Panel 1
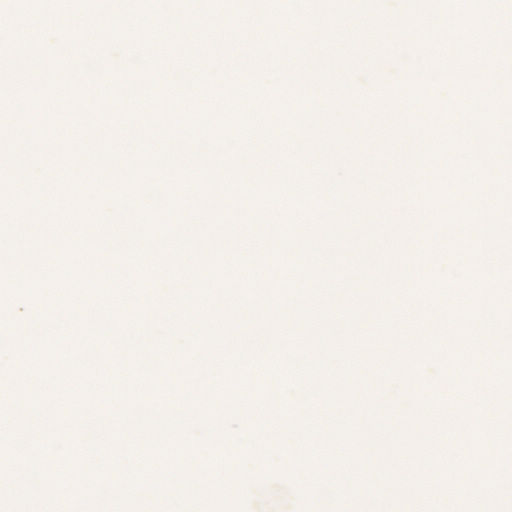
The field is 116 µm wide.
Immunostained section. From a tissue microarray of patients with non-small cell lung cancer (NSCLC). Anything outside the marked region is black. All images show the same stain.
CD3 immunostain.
Background.
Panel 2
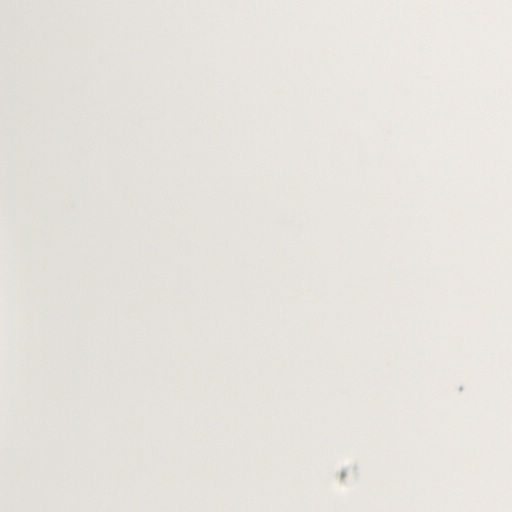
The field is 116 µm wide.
Labeled "background".
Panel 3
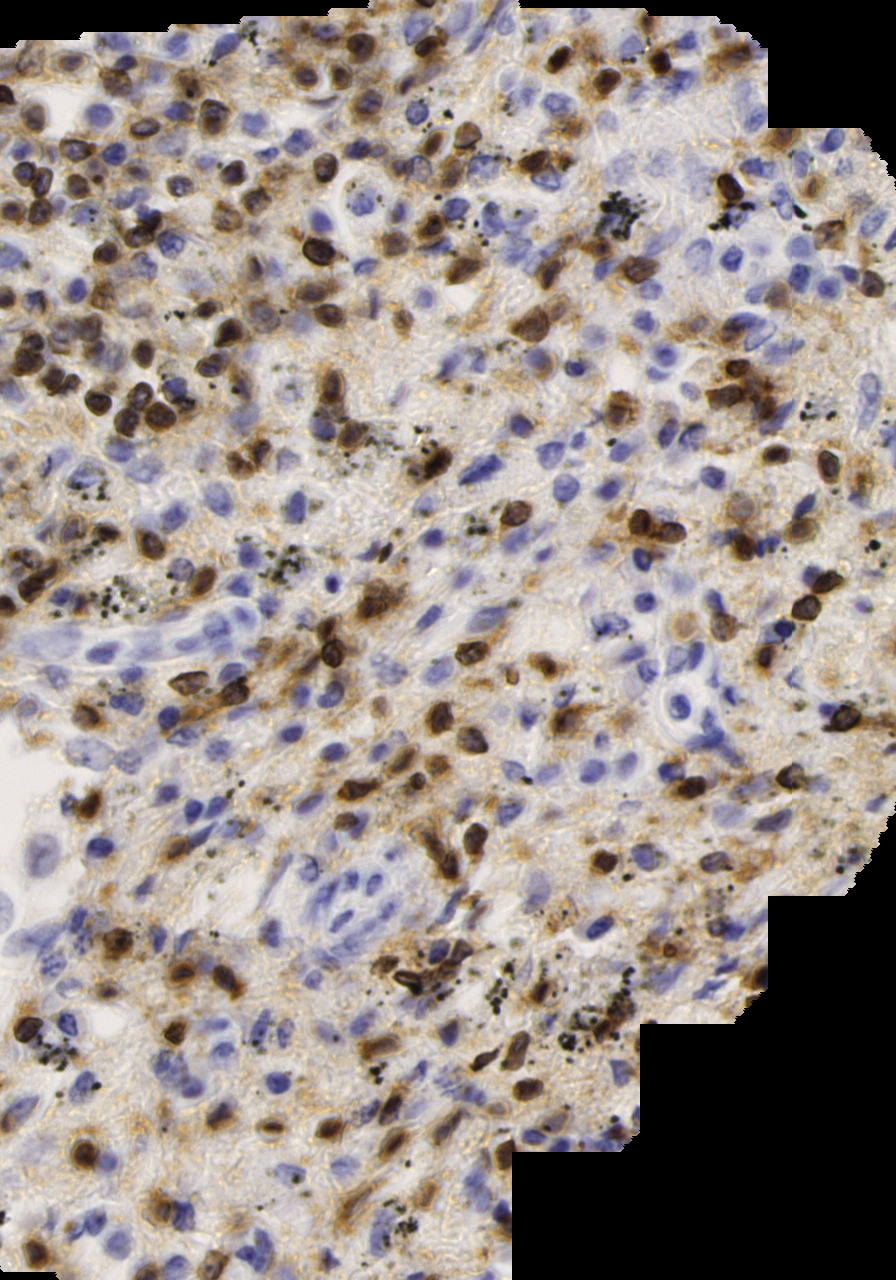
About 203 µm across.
The region was marked as immune cells.
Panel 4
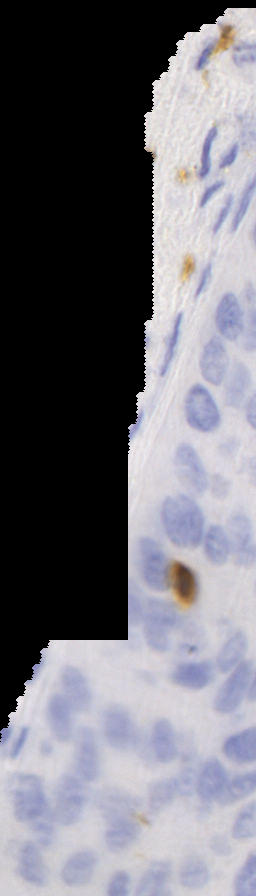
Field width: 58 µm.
Tumor cells.